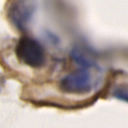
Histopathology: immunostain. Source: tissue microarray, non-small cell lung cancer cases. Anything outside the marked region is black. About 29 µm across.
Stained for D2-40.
This field shows alveolar tissue.